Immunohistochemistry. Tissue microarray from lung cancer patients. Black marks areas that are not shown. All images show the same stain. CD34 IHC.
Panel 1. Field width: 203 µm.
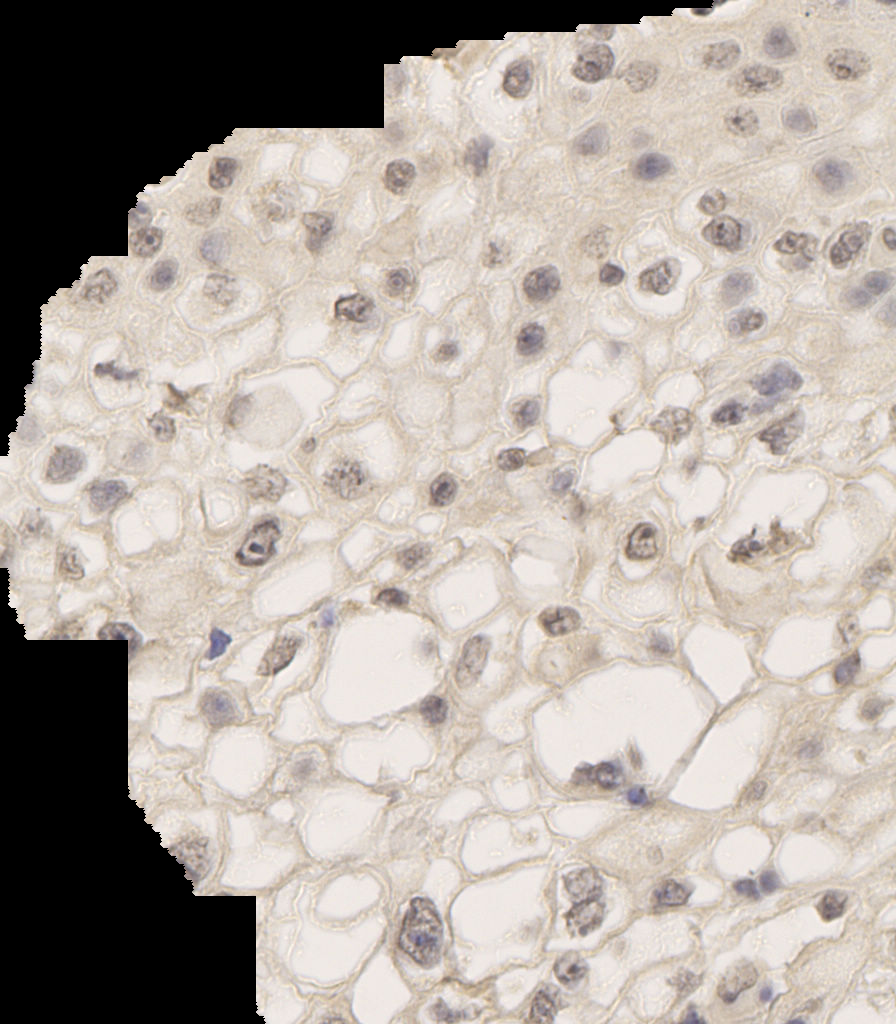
Tumor cells.
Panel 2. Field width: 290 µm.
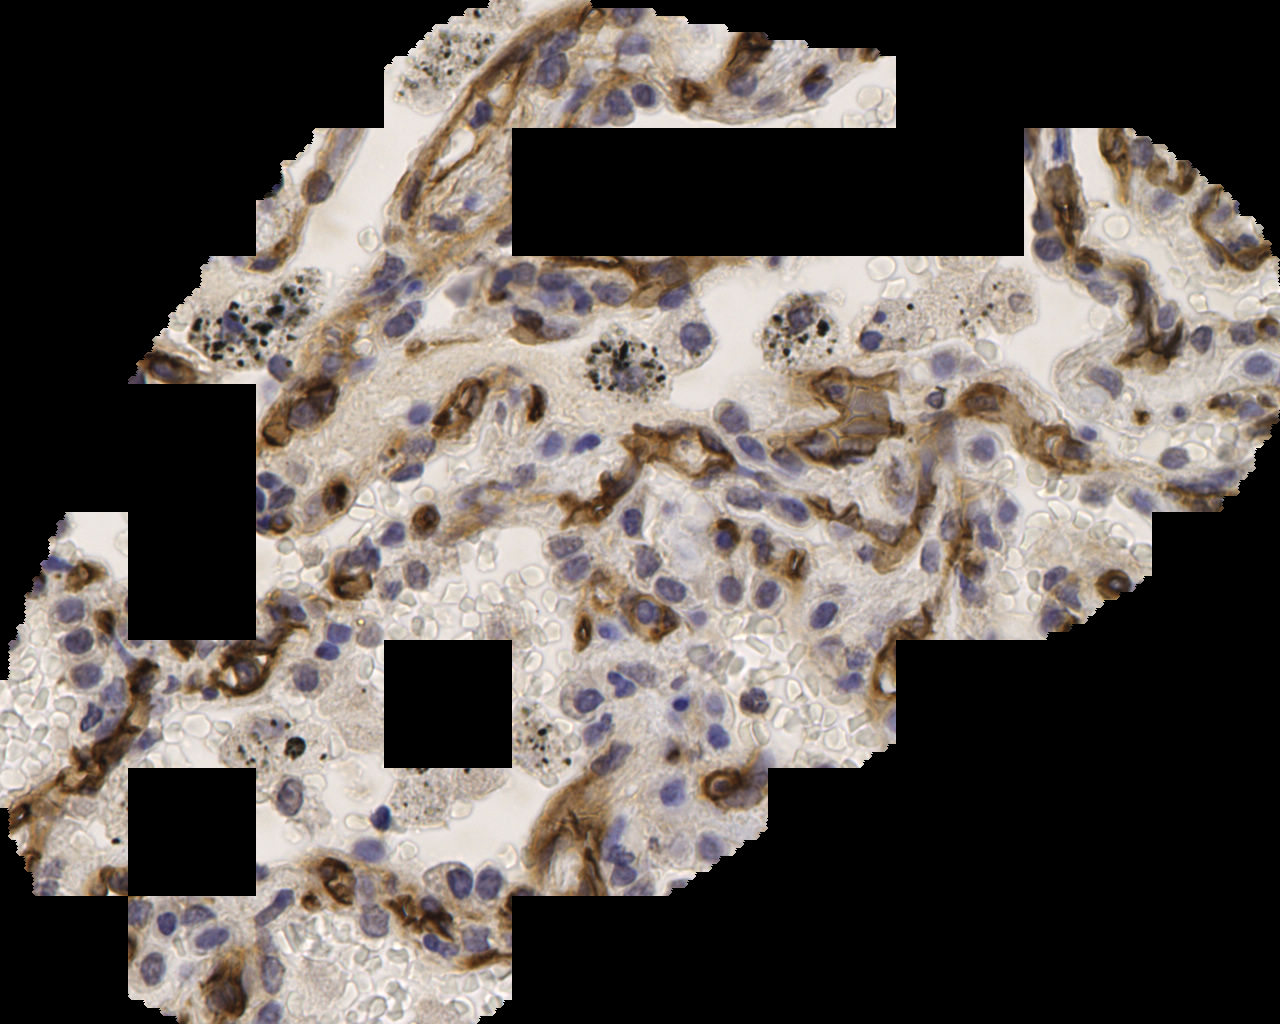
Alveolar tissue.
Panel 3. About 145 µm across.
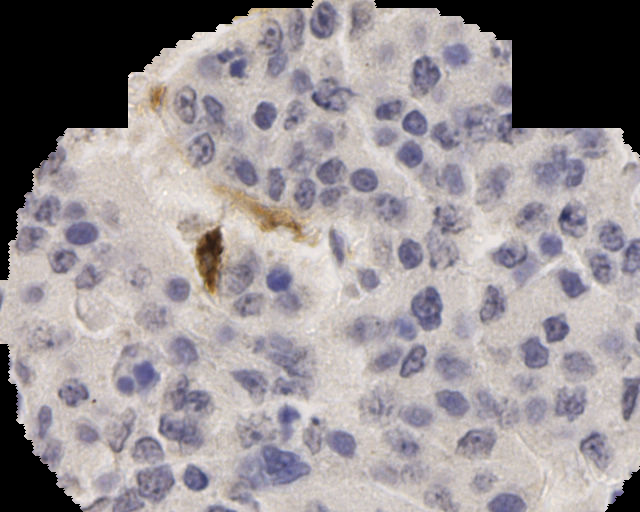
The region was marked as tumor cells.